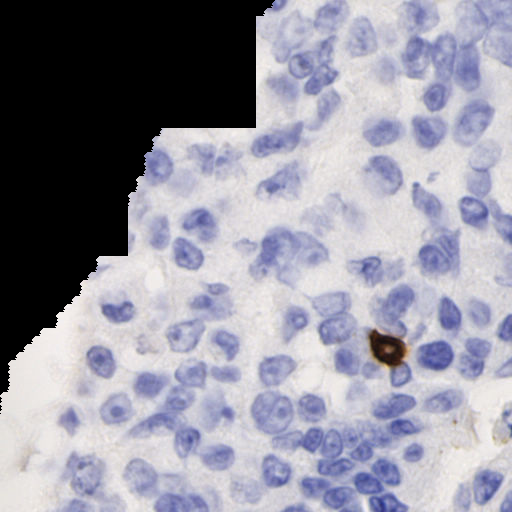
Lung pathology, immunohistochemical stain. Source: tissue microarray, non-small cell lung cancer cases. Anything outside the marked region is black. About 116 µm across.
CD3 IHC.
Tissue type: tumor.